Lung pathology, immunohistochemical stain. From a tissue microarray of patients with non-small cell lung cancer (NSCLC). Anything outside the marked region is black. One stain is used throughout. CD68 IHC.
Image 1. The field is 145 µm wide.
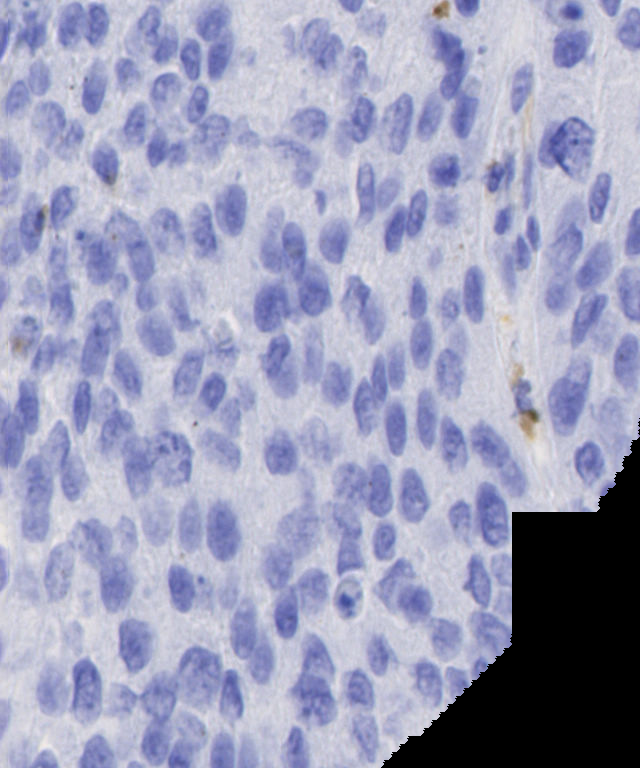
Tissue: tumor
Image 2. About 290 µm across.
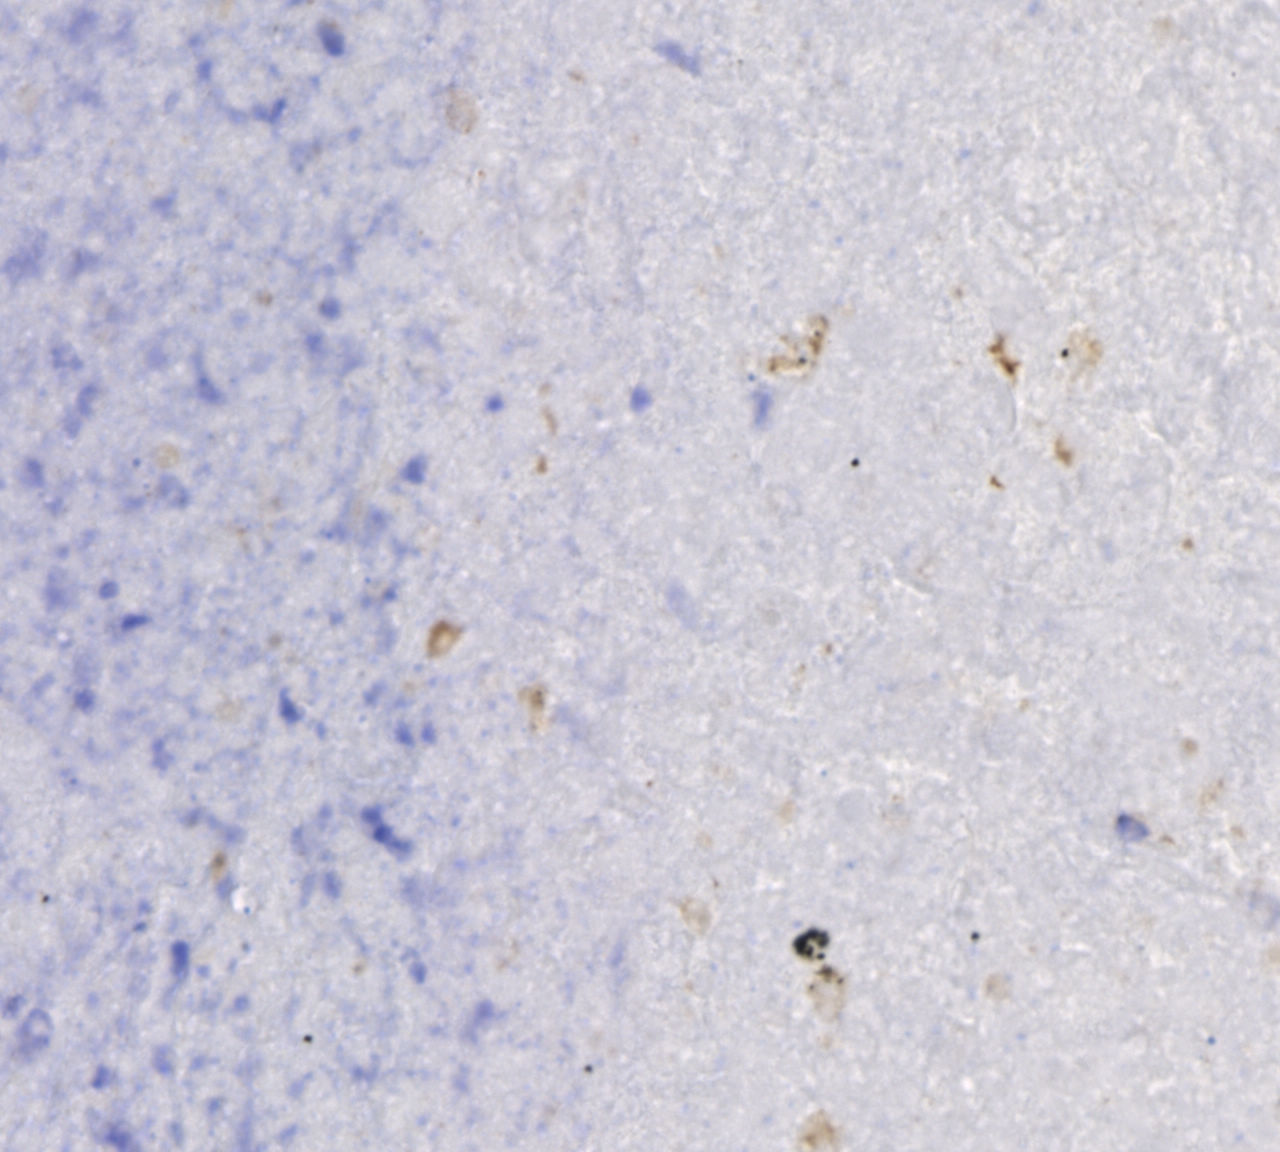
Tissue: necrosis